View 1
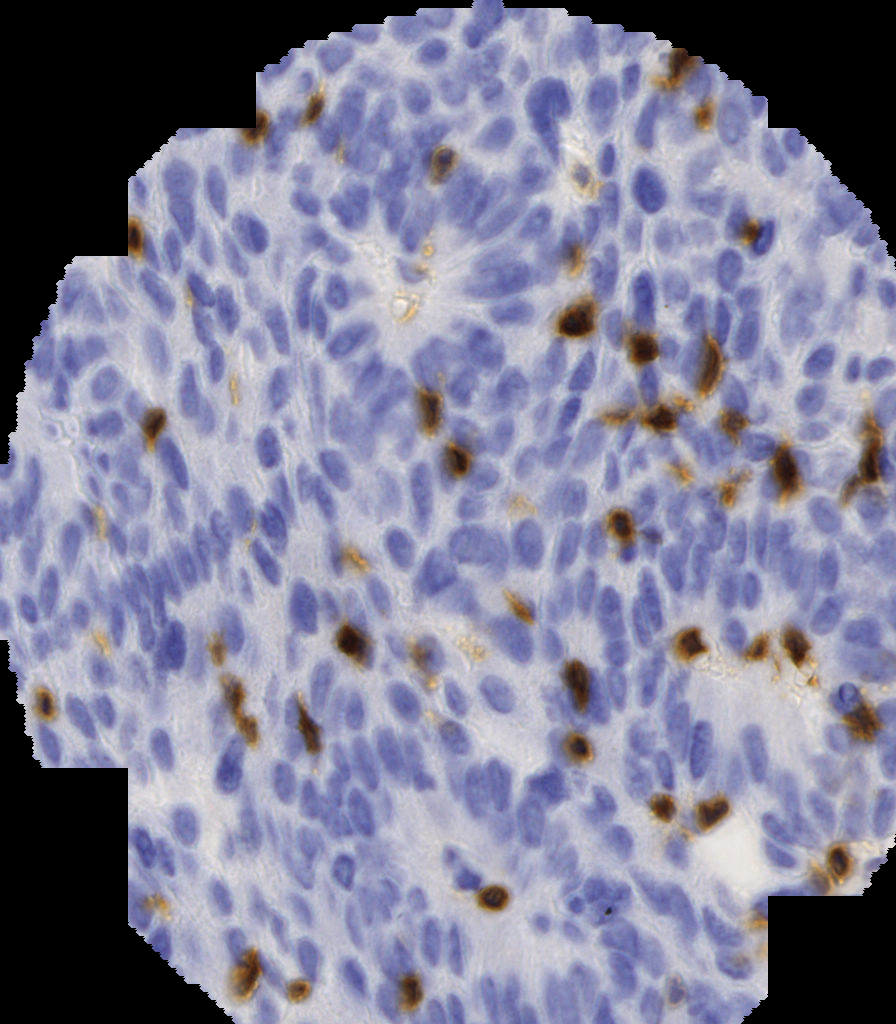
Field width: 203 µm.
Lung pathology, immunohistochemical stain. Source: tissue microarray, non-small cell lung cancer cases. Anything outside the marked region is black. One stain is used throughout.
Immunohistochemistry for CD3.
The field consists mainly of tumor.
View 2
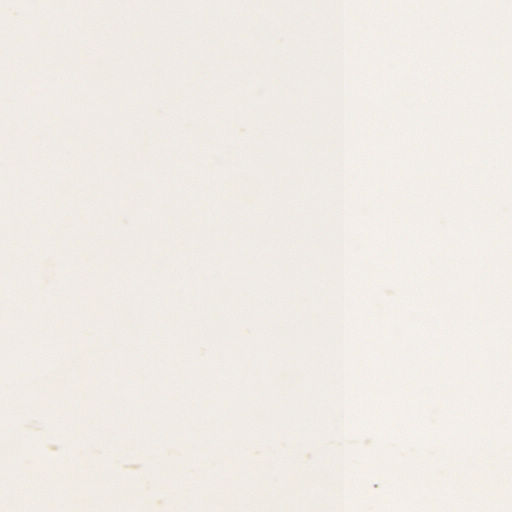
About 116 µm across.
Background.
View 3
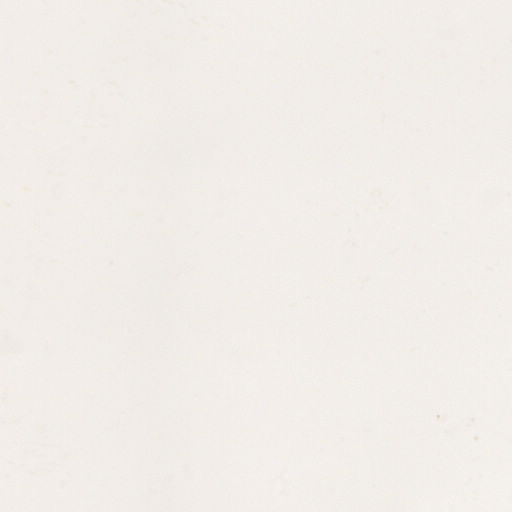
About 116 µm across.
Labeled "background".
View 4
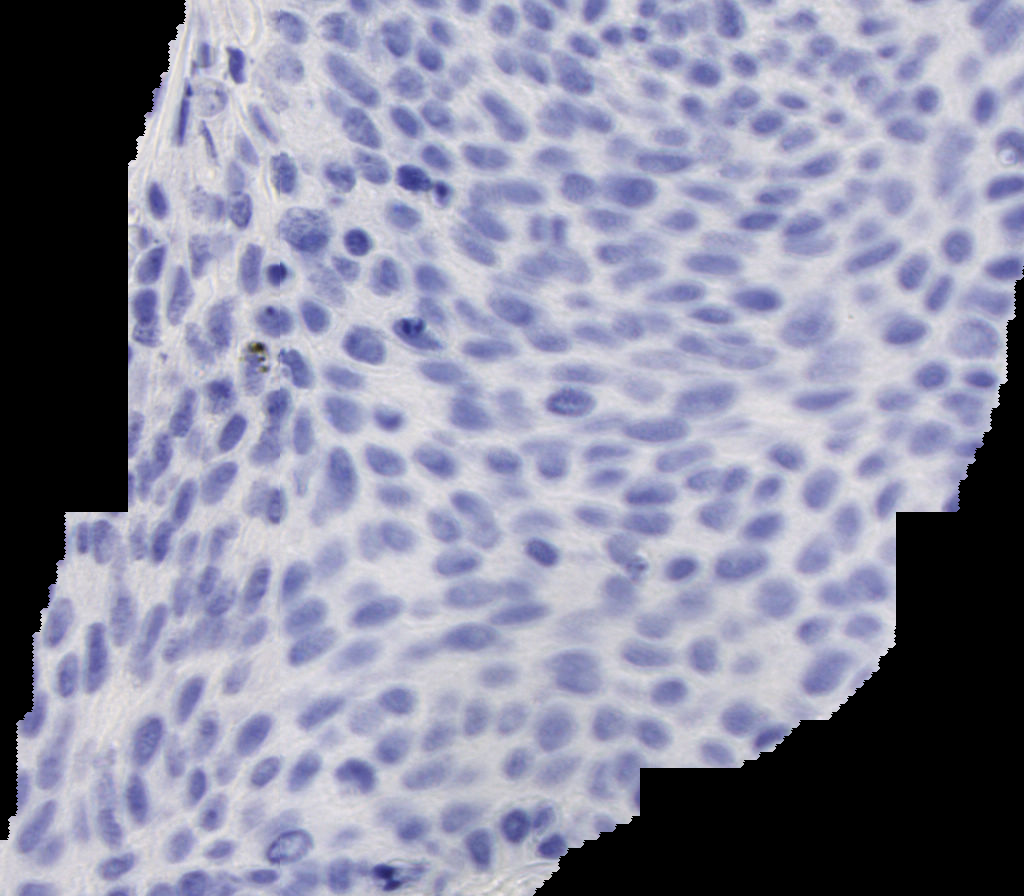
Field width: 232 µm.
Predominantly tumor.